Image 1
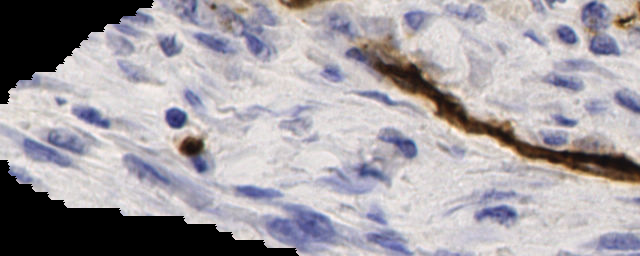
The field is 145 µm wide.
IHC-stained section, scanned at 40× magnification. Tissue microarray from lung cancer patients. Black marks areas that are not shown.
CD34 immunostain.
Stromal tissue.
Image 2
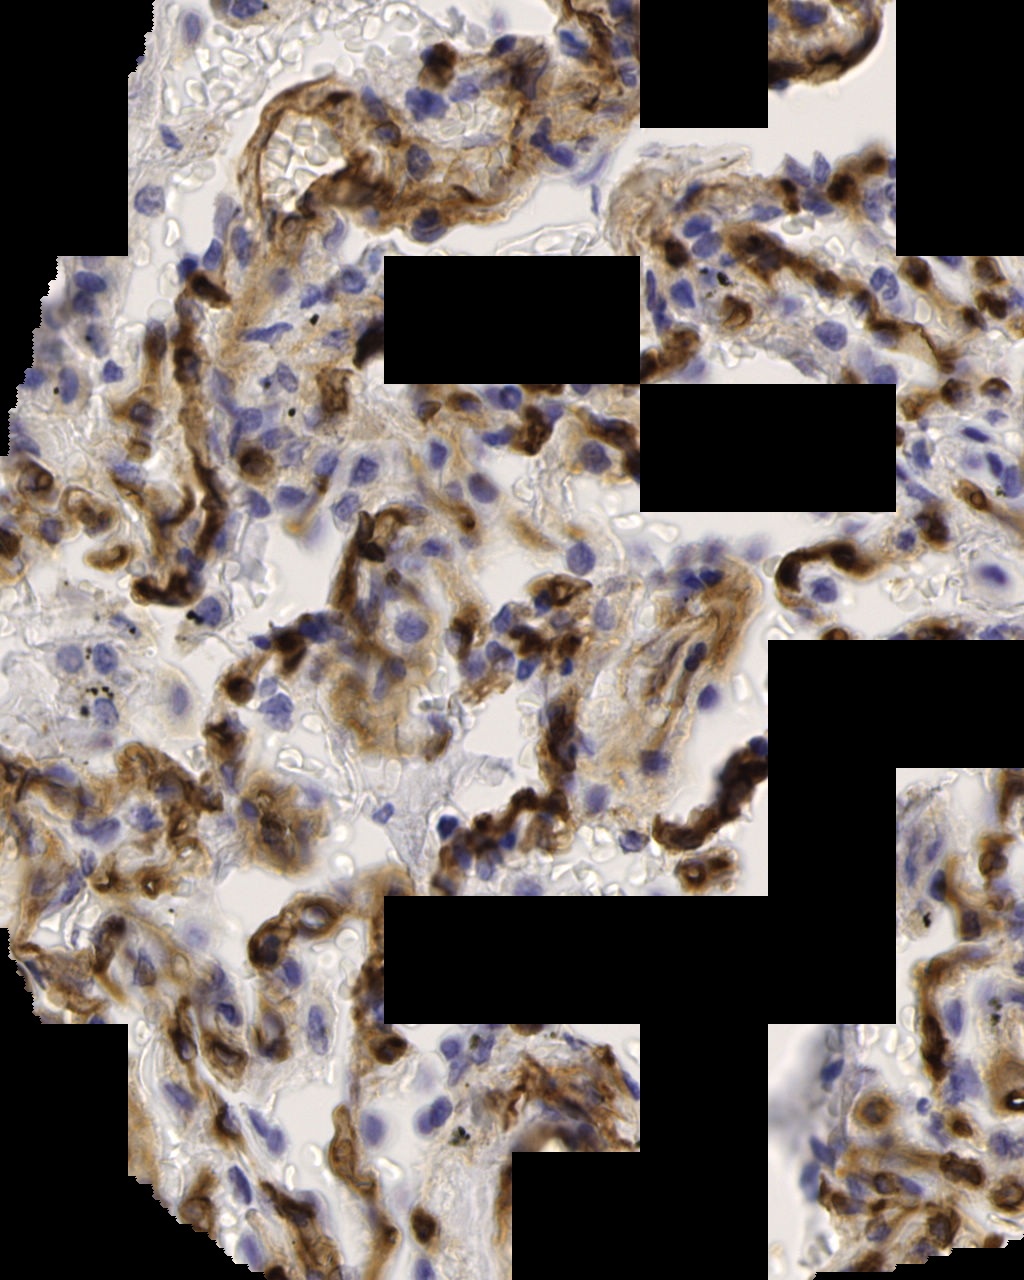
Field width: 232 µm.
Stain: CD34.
This field shows alveolar tissue.